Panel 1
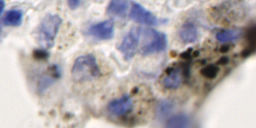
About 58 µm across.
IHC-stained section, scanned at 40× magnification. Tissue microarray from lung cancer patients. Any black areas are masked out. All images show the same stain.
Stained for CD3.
{"tissue": "alveoli"}
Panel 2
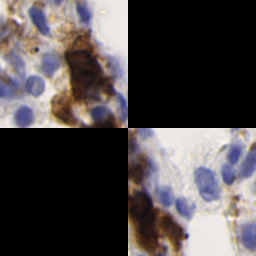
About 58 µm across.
{"tissue": "alveoli"}